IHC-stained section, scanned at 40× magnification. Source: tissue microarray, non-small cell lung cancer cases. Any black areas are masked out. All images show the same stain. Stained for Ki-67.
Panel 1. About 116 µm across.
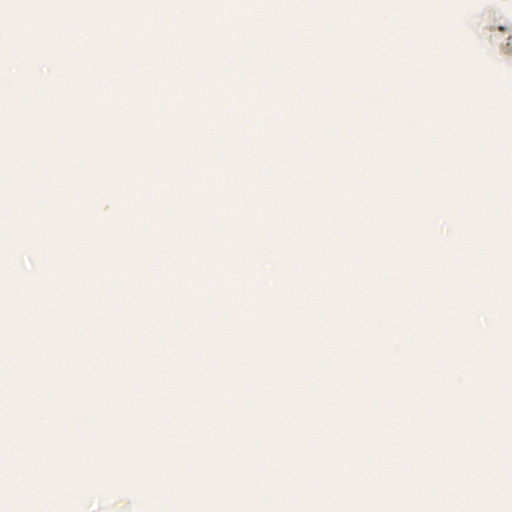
Tissue type: background.
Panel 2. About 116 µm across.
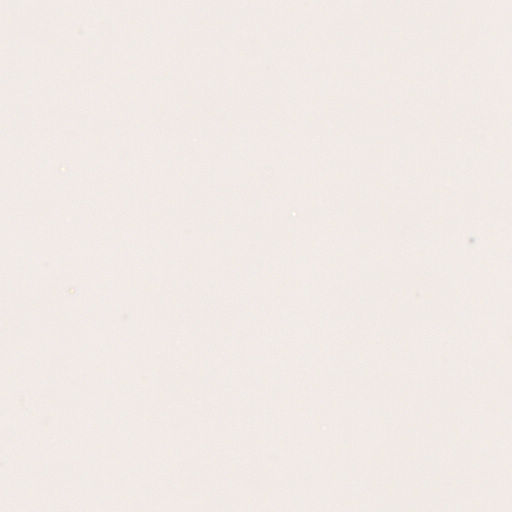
Background.